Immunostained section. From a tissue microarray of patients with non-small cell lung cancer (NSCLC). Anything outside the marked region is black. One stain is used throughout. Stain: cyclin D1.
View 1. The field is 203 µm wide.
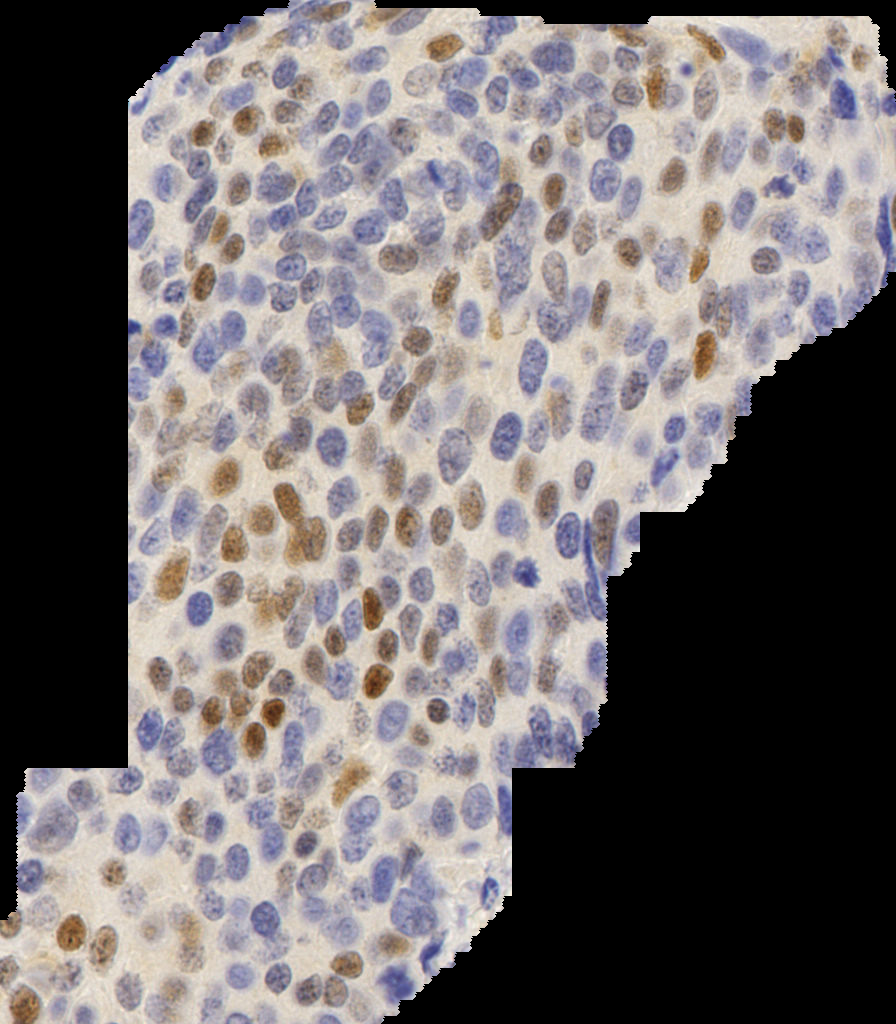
Tumor.
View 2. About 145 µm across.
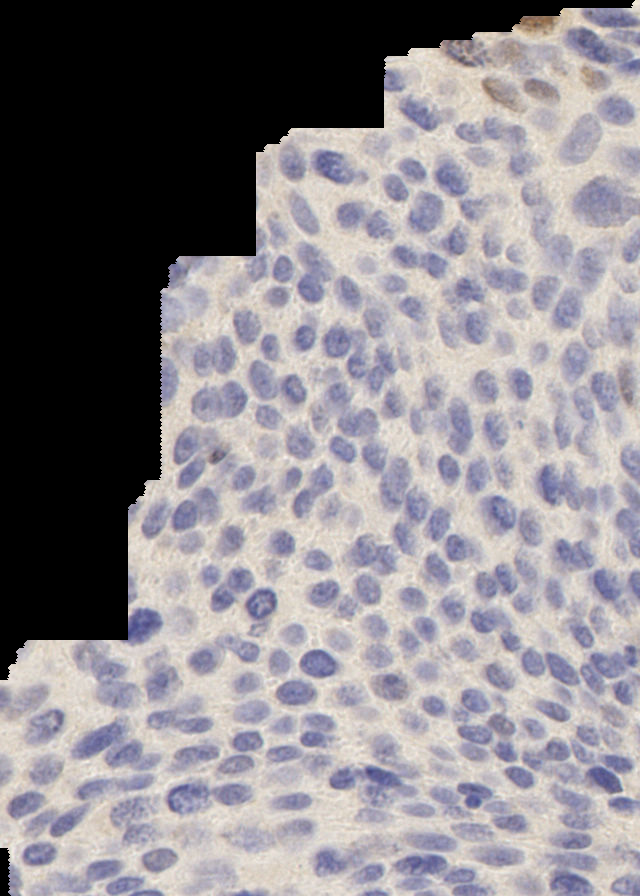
Predominantly tumor.